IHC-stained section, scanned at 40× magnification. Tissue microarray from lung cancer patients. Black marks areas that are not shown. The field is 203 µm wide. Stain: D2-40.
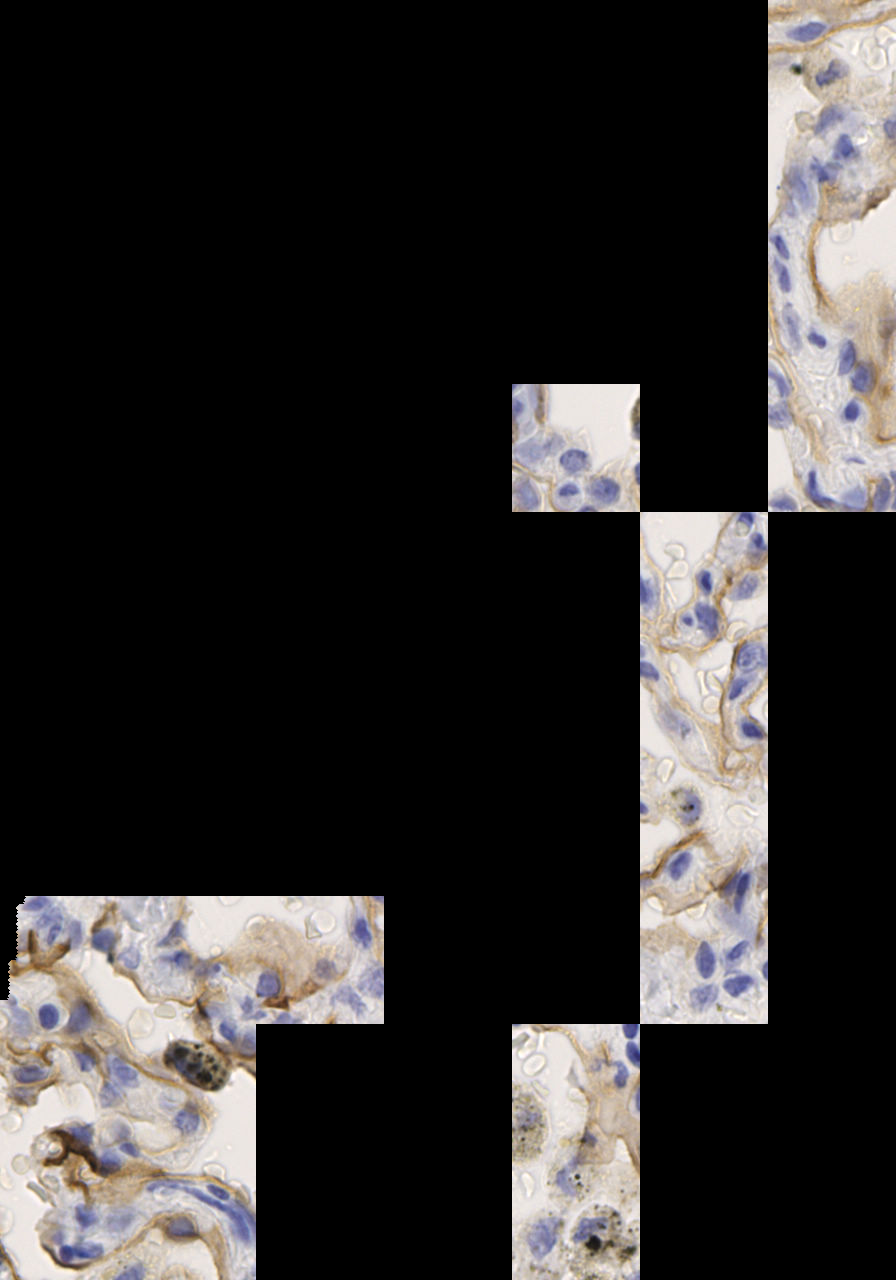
Tissue: alveoli